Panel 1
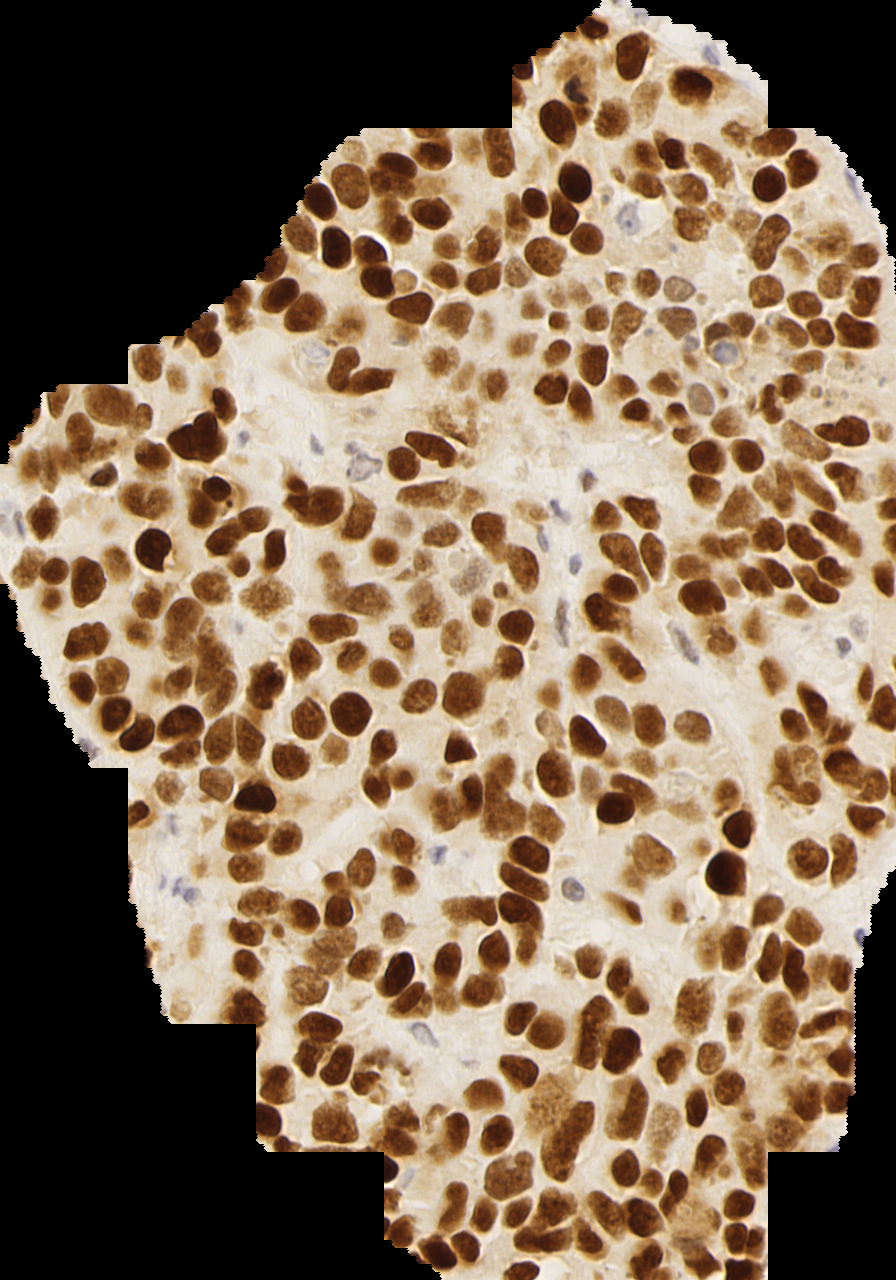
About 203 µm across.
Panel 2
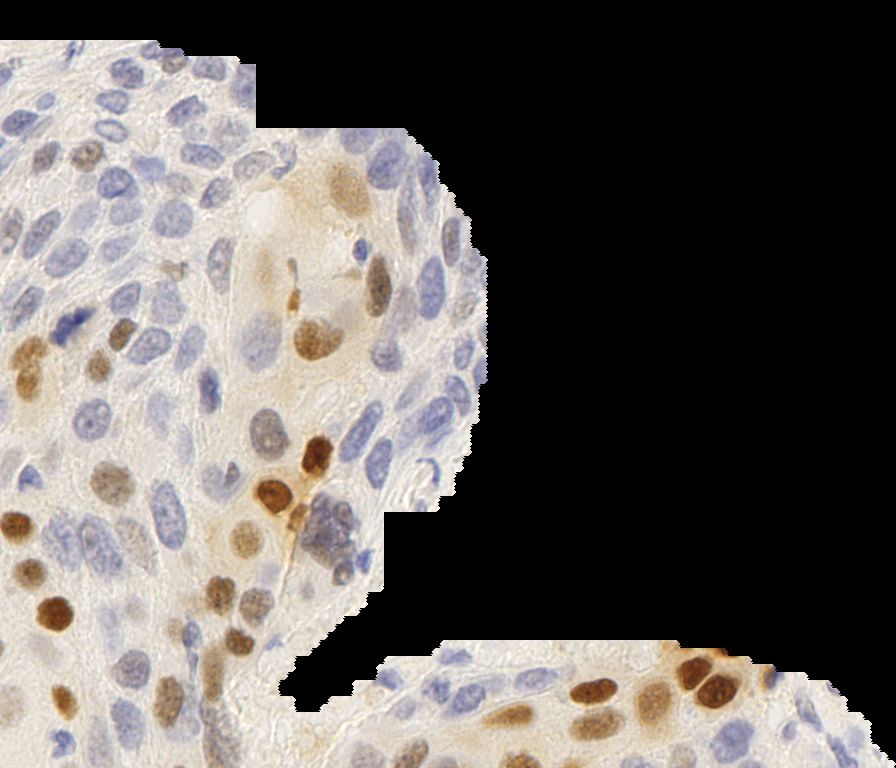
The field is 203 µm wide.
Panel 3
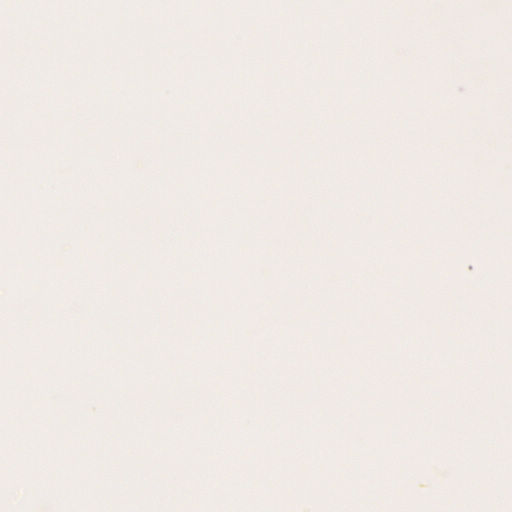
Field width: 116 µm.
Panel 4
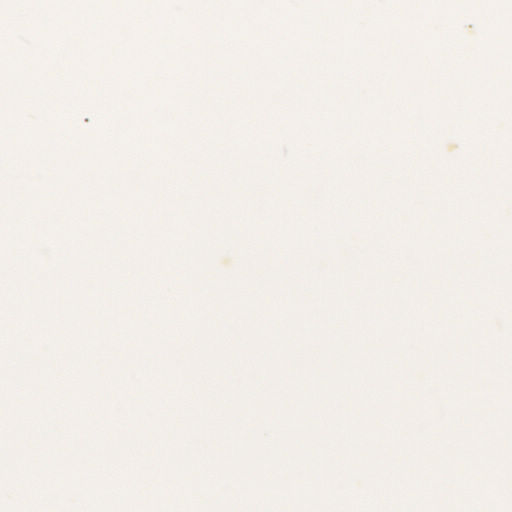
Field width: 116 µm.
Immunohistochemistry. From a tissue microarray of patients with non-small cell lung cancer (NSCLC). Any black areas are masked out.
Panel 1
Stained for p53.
This field shows tumor tissue.
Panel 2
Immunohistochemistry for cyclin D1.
Tissue type: tumor tissue.
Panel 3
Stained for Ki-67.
Labeled "background".
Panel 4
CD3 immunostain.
Tissue type: background.